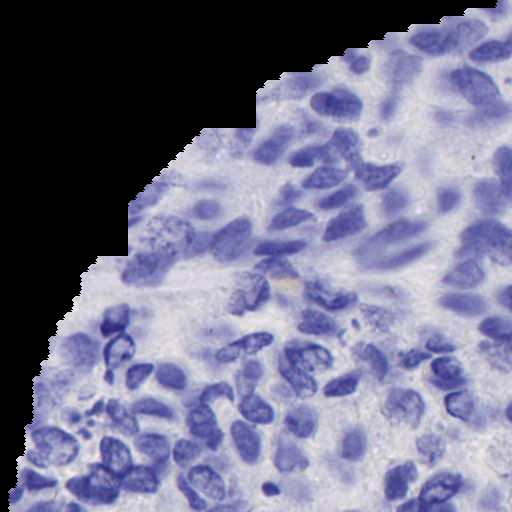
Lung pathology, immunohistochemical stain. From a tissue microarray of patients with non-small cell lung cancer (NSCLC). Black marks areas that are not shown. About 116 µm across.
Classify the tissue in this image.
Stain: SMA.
Tumor.